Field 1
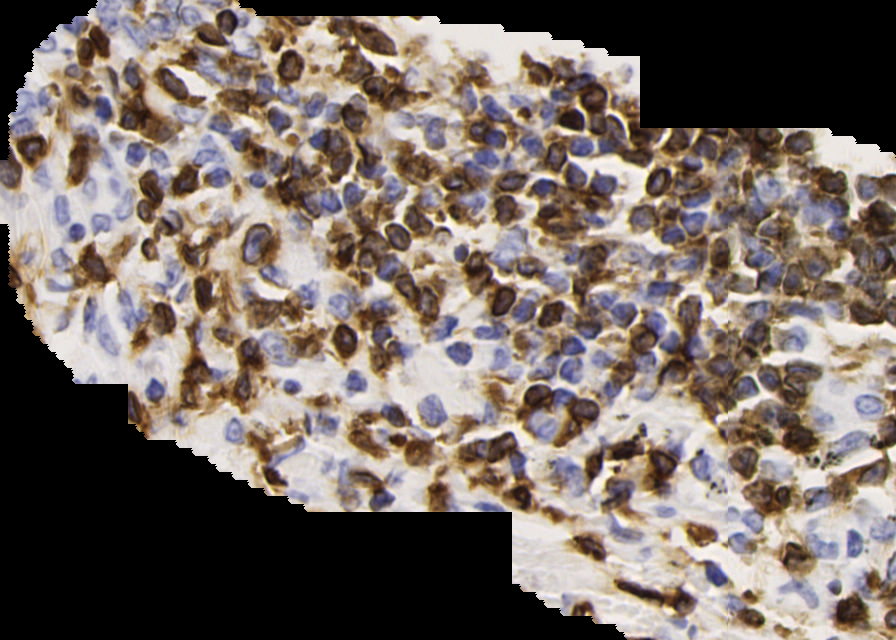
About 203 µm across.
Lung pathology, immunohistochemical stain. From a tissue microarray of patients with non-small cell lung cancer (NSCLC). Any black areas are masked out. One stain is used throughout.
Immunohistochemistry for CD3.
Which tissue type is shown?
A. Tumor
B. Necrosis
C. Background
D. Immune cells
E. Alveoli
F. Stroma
D. Immune cells
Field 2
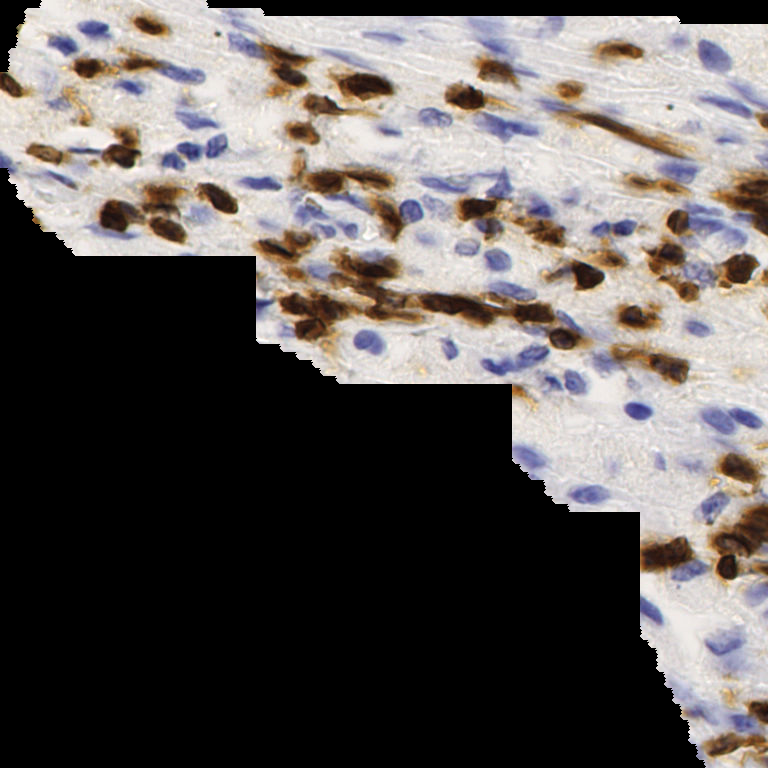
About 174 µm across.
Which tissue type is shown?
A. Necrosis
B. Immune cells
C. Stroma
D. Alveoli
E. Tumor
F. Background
B. Immune cells